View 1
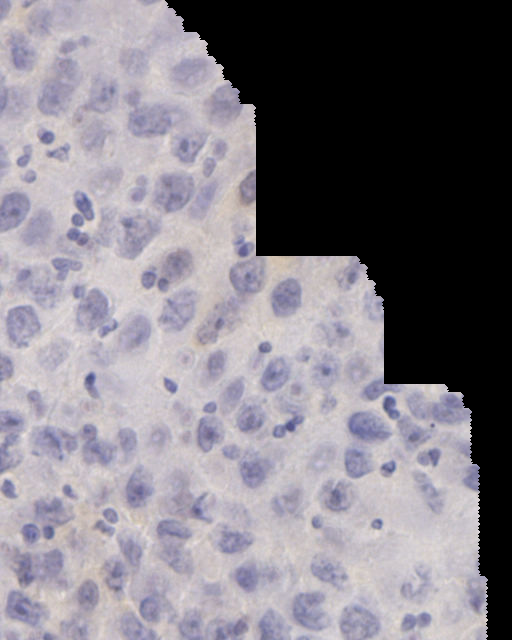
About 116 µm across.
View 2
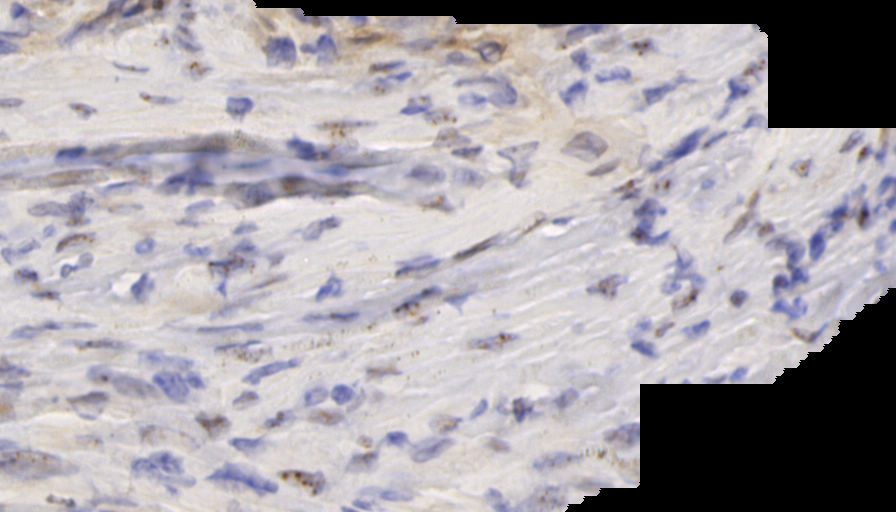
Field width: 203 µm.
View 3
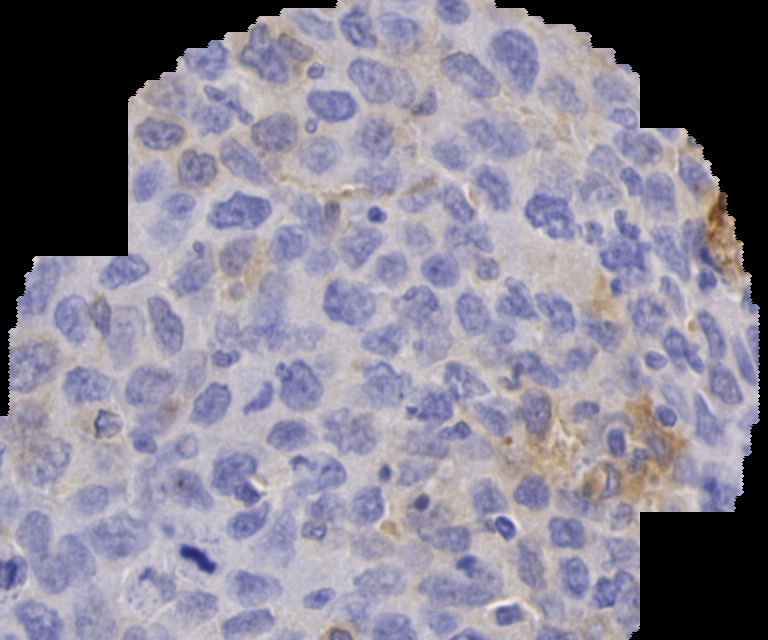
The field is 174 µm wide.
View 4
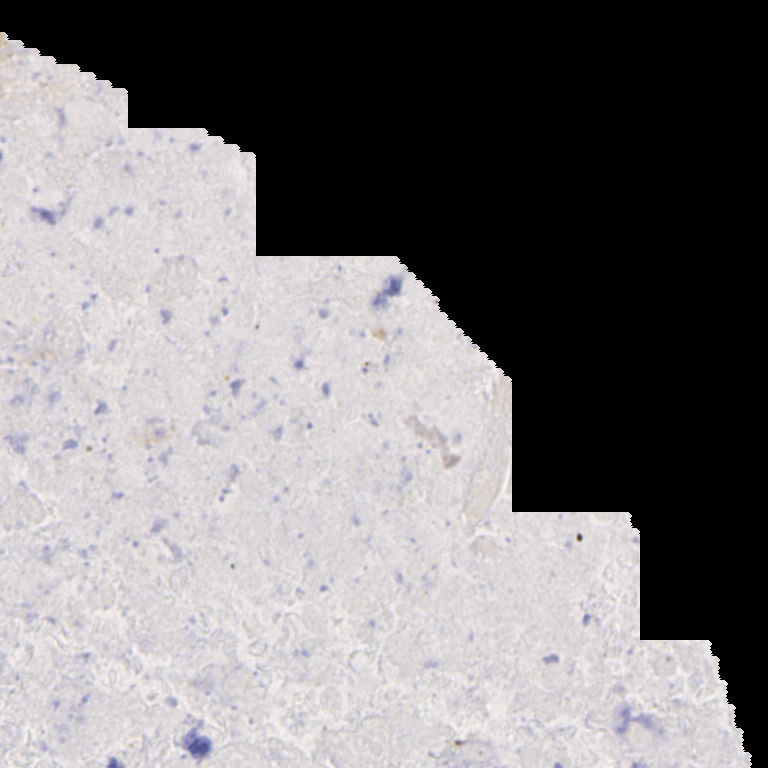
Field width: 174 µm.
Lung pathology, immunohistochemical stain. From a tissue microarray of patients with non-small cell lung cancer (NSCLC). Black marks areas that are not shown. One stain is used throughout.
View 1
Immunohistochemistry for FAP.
Tumor.
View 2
This field shows stromal tissue.
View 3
The field consists mainly of tumor.
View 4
Tissue type: necrosis.